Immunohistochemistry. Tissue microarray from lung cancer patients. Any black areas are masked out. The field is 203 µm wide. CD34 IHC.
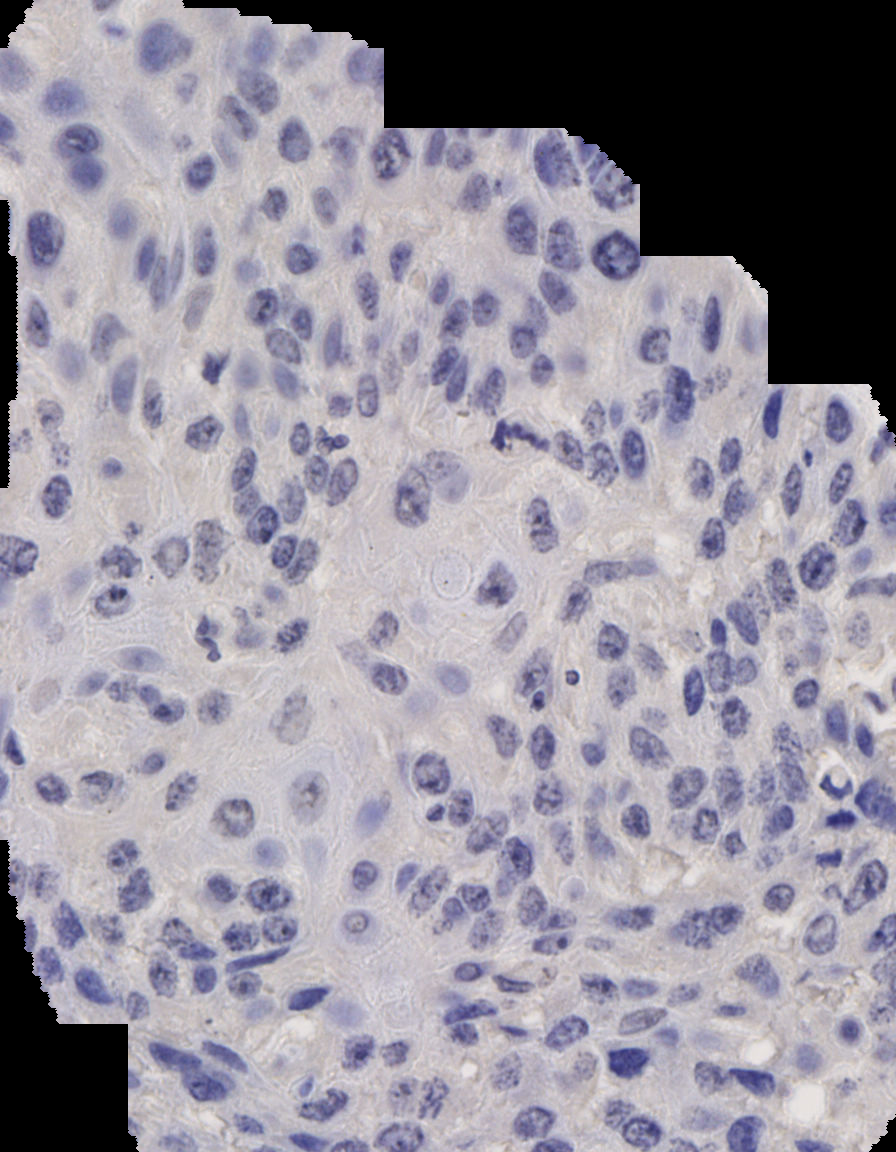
The region was marked as tumor tissue.